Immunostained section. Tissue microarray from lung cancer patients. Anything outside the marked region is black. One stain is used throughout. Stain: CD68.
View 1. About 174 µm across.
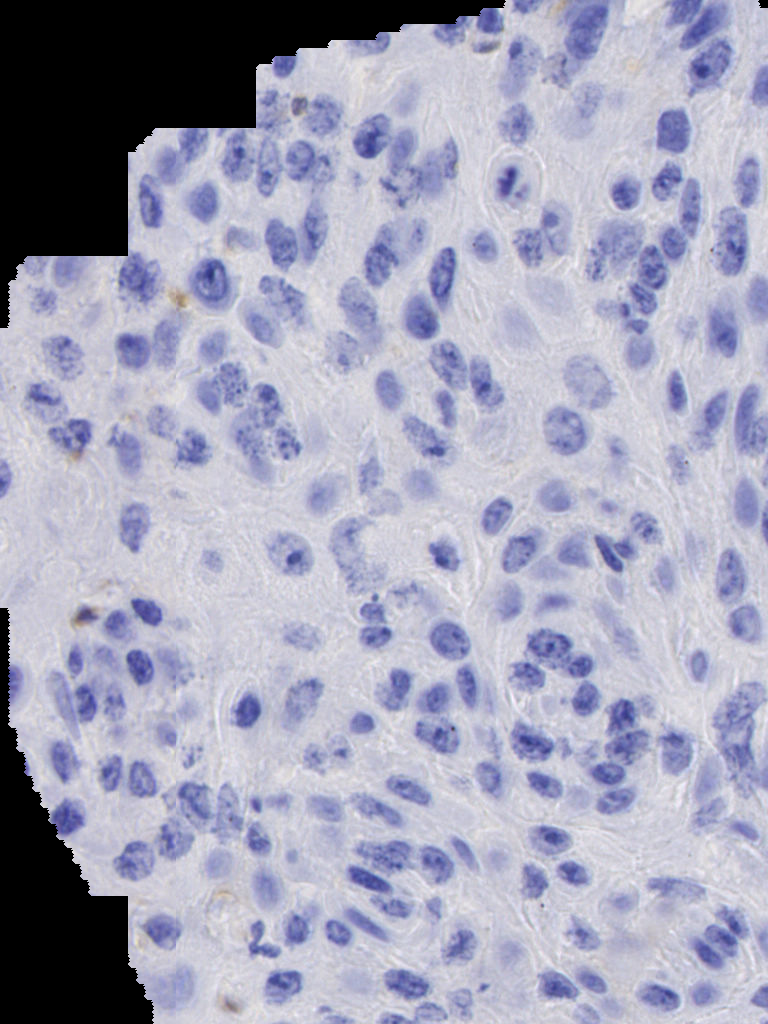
Tumor cells.
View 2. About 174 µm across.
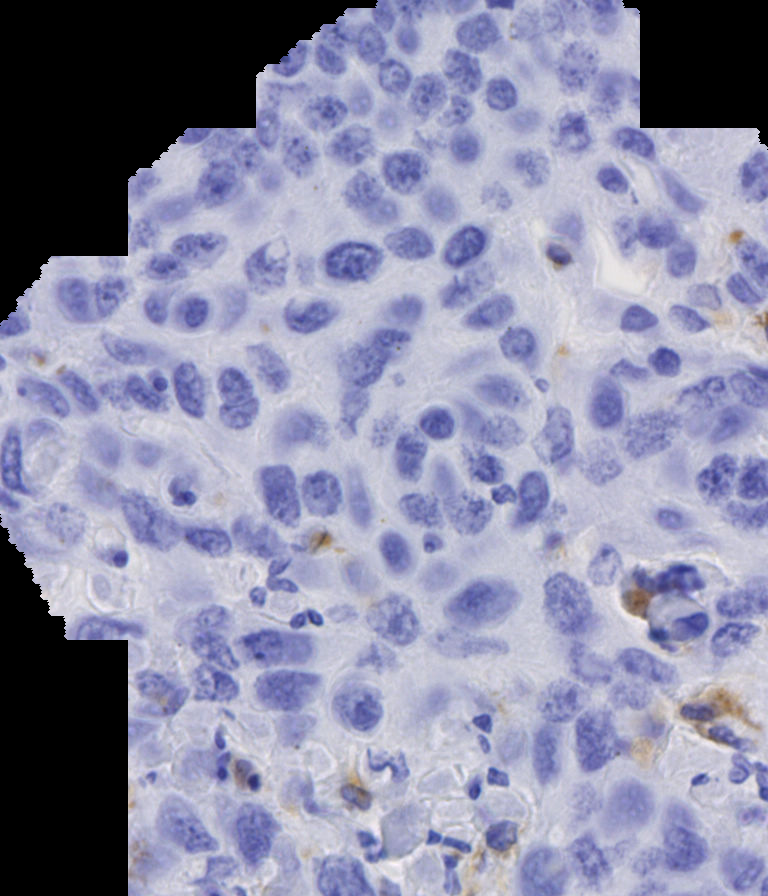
Tumor cells.
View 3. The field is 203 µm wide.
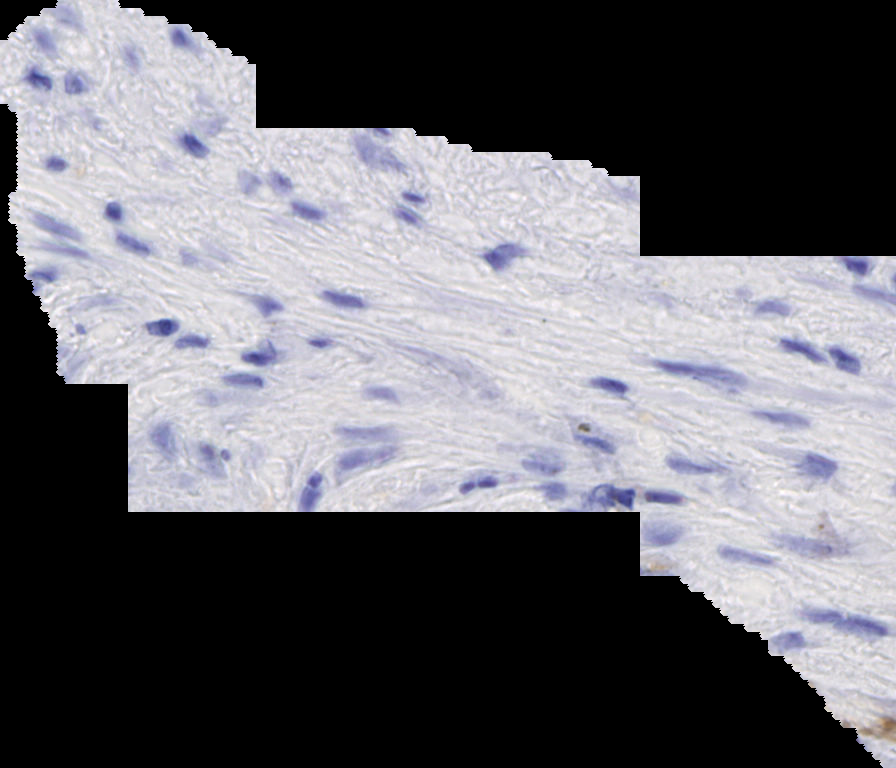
Stromal tissue.